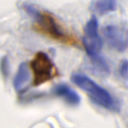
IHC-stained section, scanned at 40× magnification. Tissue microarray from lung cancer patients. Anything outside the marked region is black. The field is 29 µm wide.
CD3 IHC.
The region was marked as alveoli.